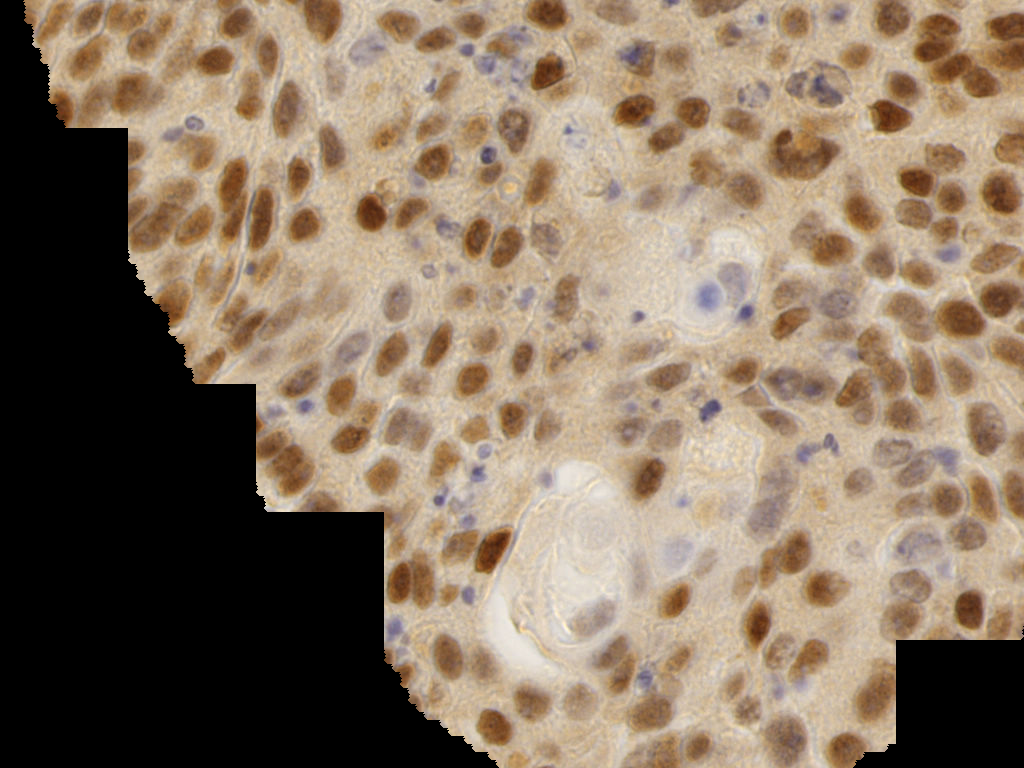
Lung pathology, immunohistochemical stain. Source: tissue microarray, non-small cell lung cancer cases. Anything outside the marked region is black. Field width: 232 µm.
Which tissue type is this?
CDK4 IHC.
Tumor cells.